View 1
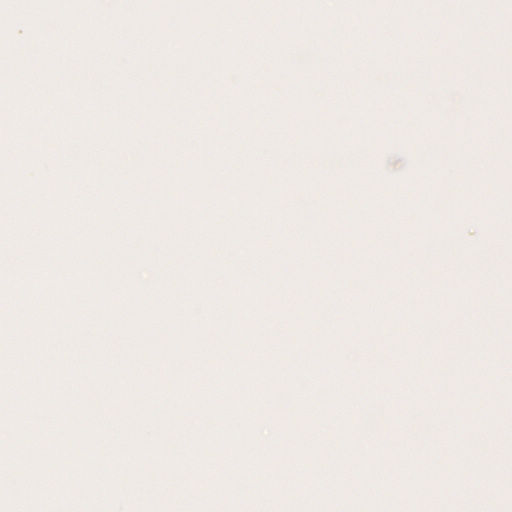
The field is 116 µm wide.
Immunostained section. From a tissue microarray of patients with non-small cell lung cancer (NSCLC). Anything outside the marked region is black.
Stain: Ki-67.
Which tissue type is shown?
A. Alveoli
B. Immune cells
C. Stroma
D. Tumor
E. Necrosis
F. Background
F. Background
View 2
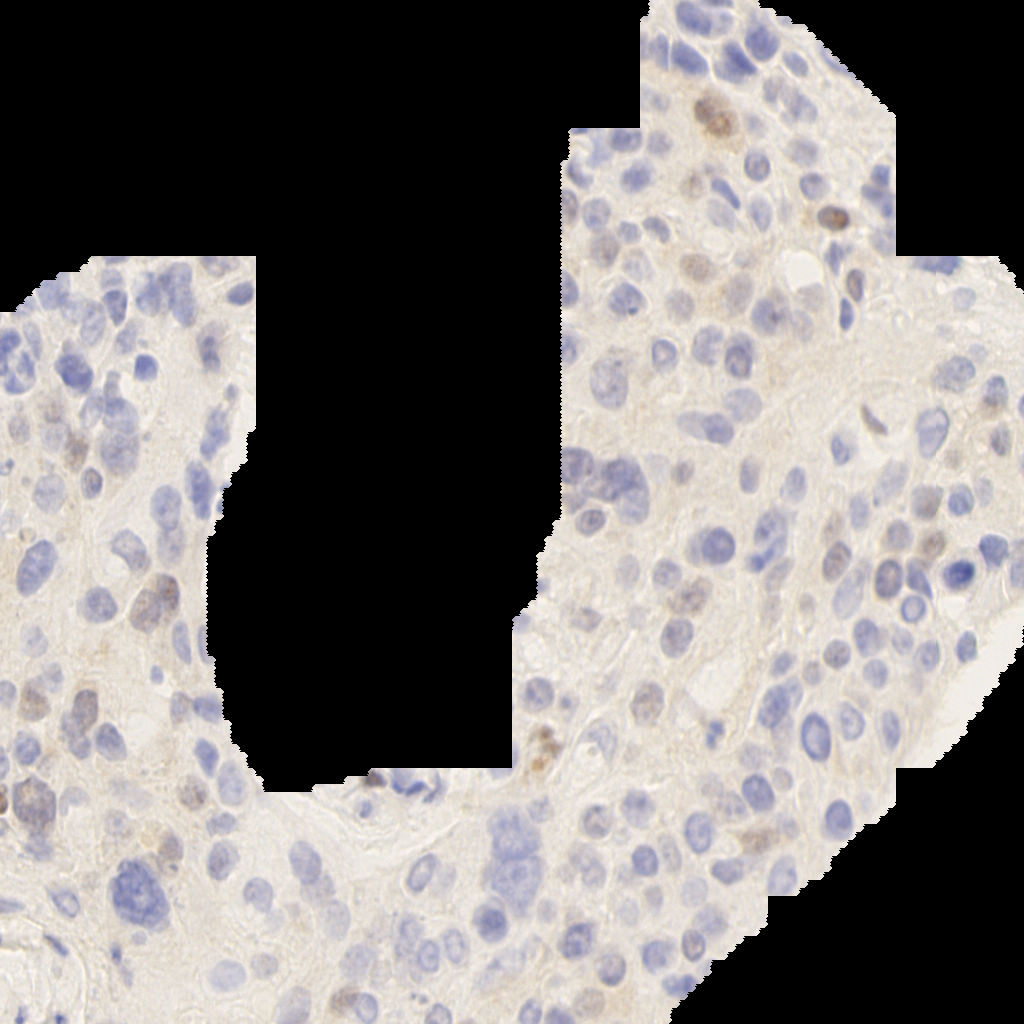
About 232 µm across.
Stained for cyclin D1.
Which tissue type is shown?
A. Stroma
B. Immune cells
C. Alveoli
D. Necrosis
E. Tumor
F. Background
E. Tumor